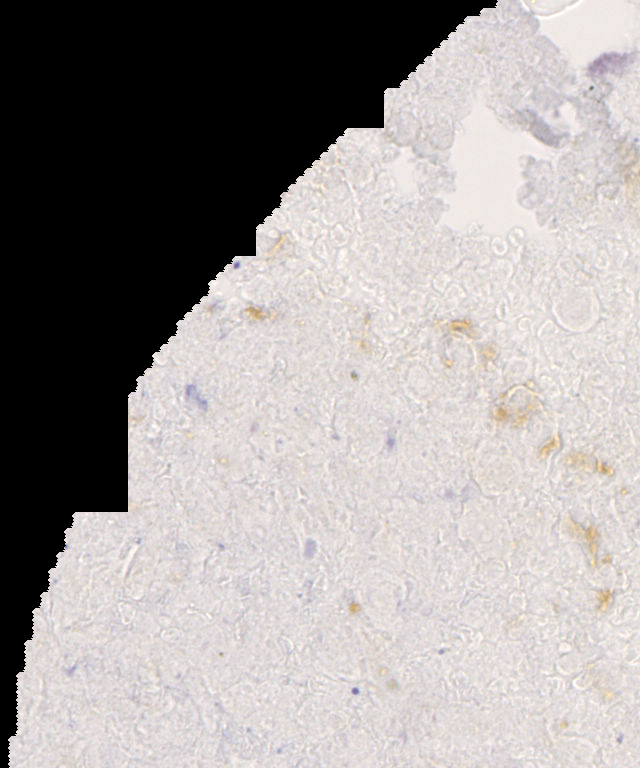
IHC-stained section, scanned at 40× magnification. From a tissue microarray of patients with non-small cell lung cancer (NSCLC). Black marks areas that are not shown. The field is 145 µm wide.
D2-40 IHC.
Tissue type: necrosis.